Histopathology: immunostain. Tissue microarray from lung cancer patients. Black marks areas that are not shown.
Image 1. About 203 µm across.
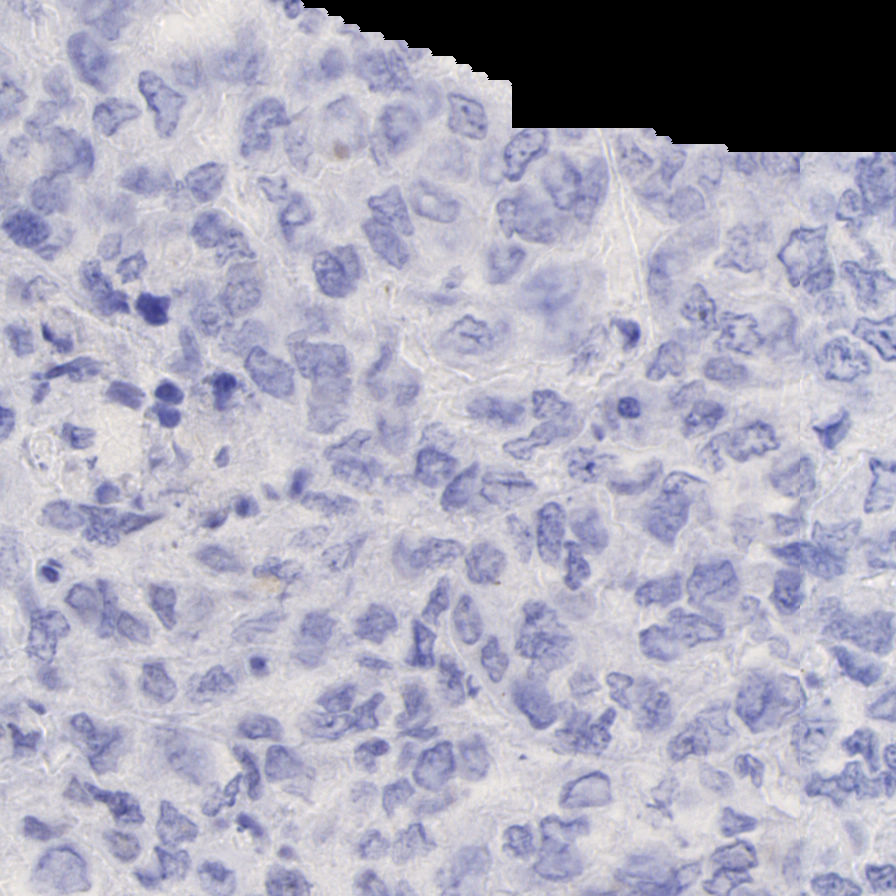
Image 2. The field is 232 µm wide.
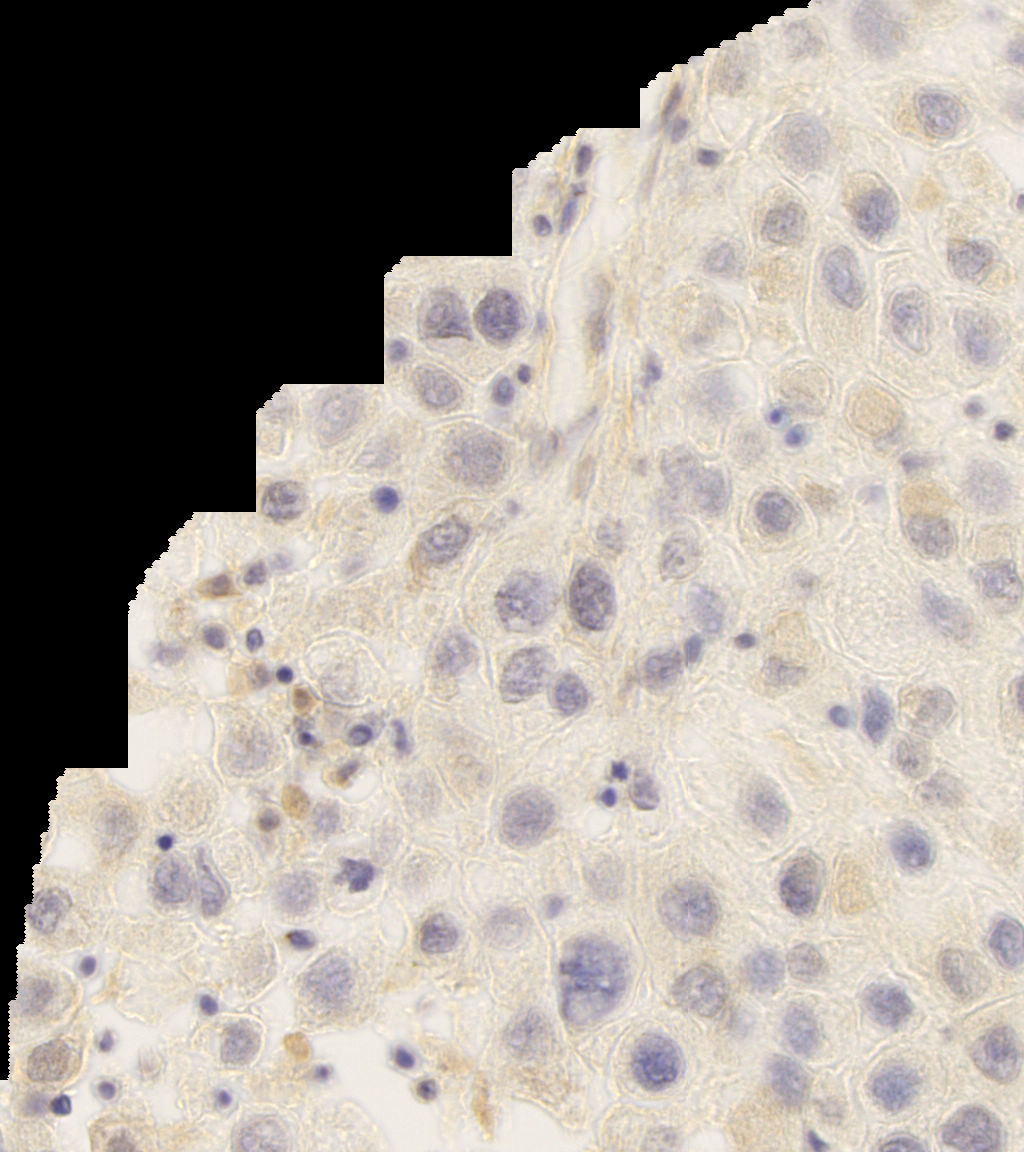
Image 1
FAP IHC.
Tissue type: tumor cells.
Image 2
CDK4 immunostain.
The field consists mainly of tumor cells.